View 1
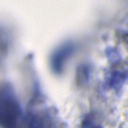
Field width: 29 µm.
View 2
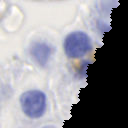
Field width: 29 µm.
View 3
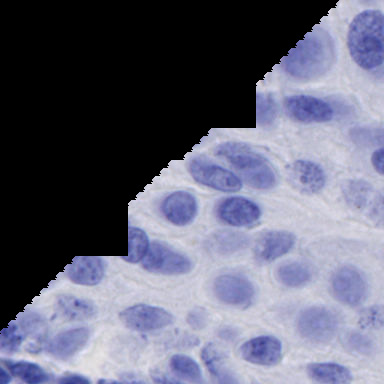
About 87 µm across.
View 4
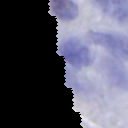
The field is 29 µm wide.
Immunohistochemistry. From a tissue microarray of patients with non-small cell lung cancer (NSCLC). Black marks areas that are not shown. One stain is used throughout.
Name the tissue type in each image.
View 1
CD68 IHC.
Alveolar tissue.
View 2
Alveolar tissue.
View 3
Tumor.
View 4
Tumor.